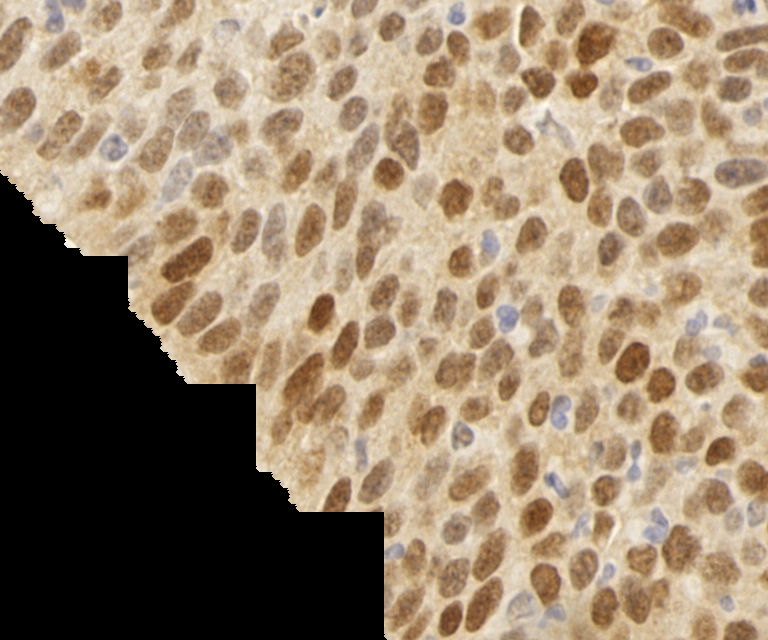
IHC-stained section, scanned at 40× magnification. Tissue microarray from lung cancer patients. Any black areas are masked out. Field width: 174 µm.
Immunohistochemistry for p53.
Tissue type: tumor.